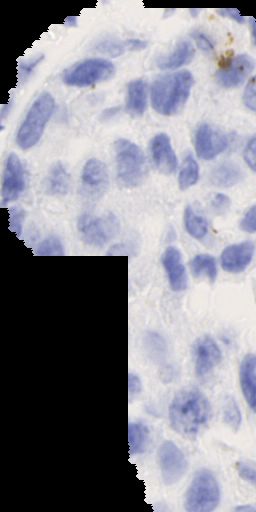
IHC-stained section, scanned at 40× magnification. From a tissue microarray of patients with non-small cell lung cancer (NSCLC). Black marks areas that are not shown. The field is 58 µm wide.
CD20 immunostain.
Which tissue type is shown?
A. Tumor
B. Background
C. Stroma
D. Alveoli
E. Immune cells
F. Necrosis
A. Tumor